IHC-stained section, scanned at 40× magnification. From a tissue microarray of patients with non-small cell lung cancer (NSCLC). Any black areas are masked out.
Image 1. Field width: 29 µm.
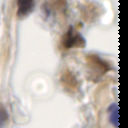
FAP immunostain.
Predominantly alveolar tissue.
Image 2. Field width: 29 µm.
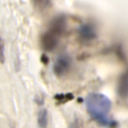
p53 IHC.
The field consists mainly of alveolar tissue.